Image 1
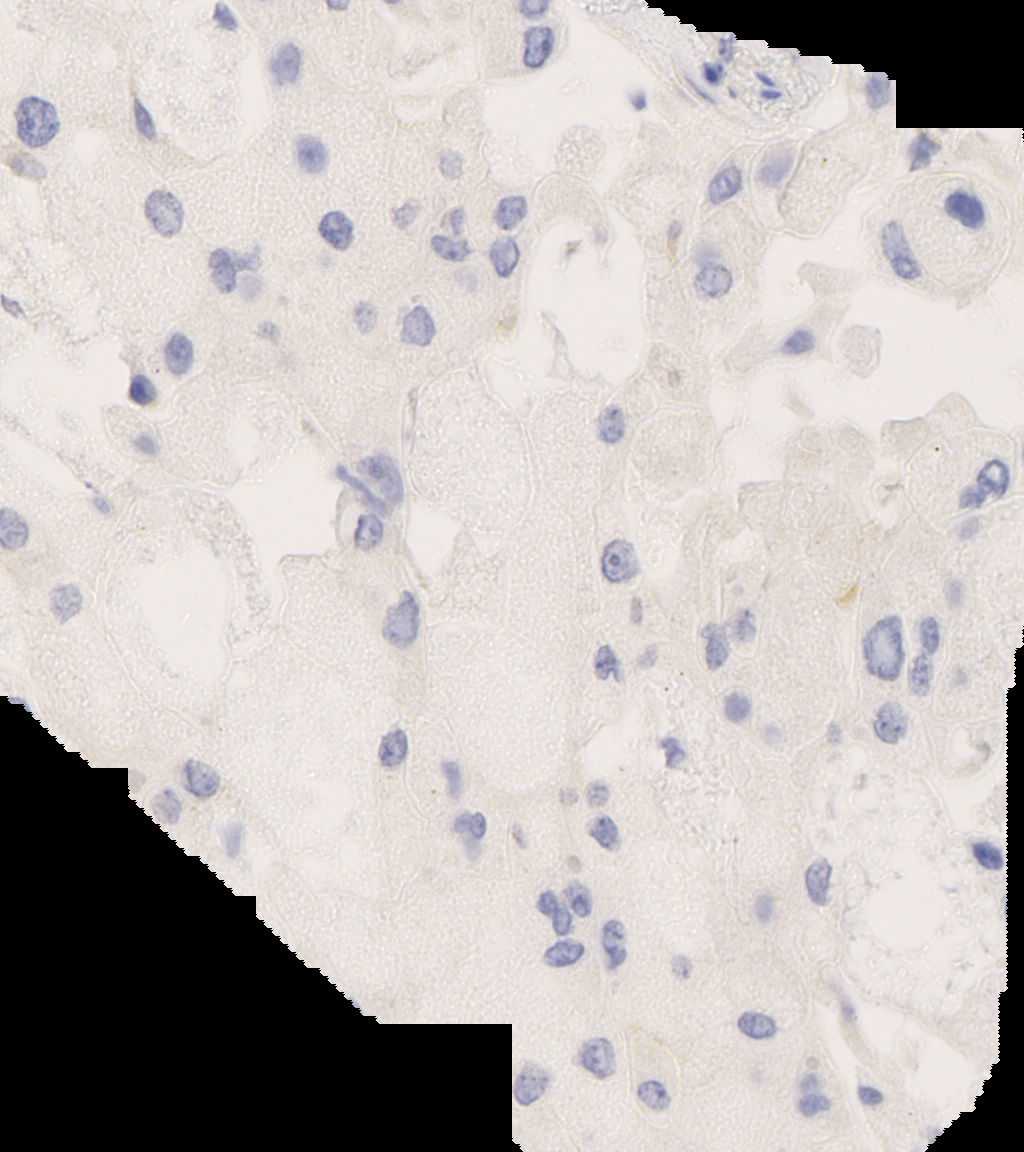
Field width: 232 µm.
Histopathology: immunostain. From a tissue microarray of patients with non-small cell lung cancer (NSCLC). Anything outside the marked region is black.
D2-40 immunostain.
Predominantly tumor tissue.
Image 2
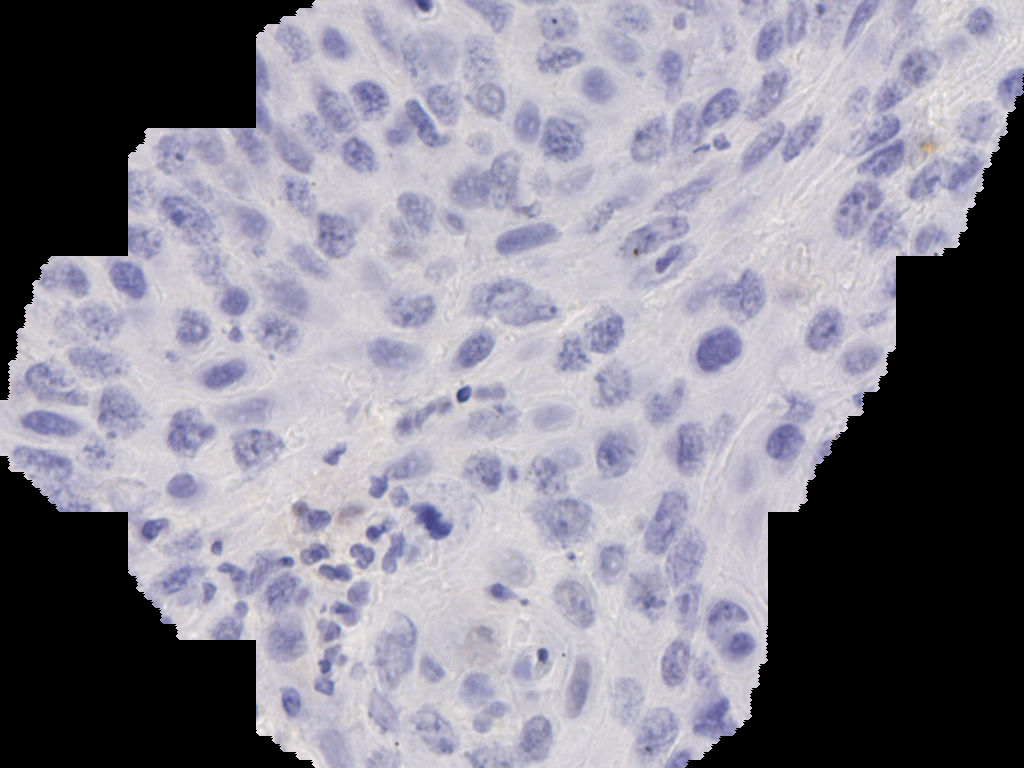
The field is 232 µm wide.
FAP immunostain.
Tumor tissue.
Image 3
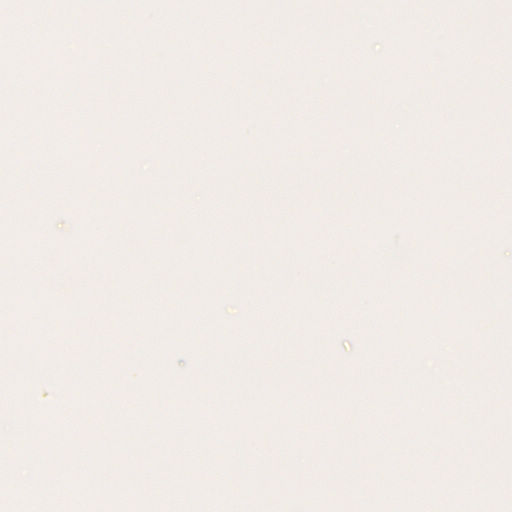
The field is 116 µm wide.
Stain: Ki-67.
Tissue type: background.
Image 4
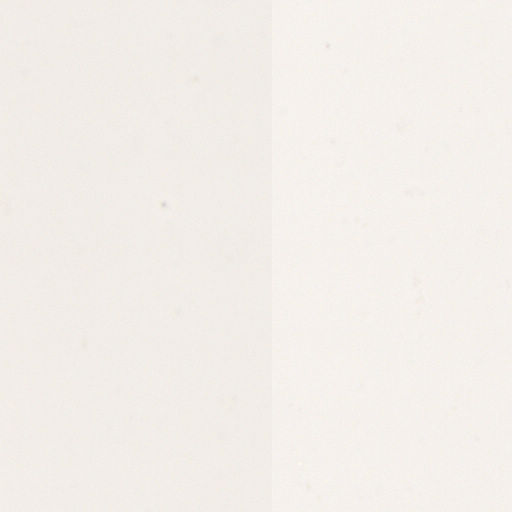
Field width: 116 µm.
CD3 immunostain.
Tissue type: background.